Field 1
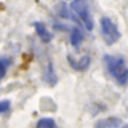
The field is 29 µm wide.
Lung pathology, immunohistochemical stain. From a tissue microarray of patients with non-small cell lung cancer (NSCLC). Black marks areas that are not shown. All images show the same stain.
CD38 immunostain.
Tissue type: alveolar tissue.
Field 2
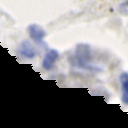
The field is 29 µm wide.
Alveolar tissue.